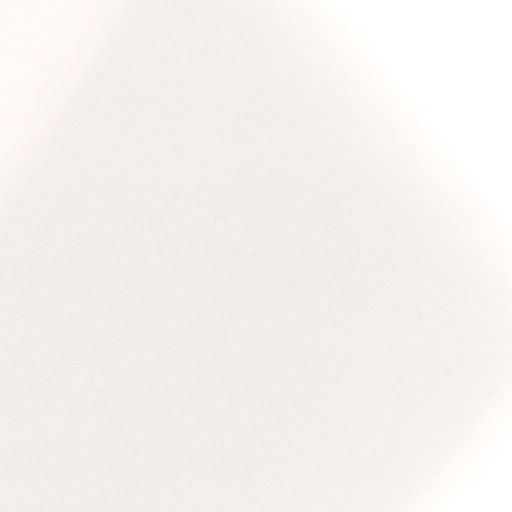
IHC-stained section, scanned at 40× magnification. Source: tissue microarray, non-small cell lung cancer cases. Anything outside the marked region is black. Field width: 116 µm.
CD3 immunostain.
Tissue type: background.